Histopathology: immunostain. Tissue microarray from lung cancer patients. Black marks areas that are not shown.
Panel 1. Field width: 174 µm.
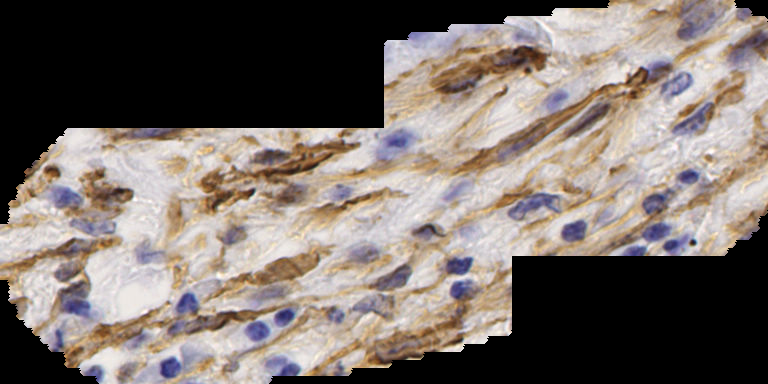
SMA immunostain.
Stromal tissue.
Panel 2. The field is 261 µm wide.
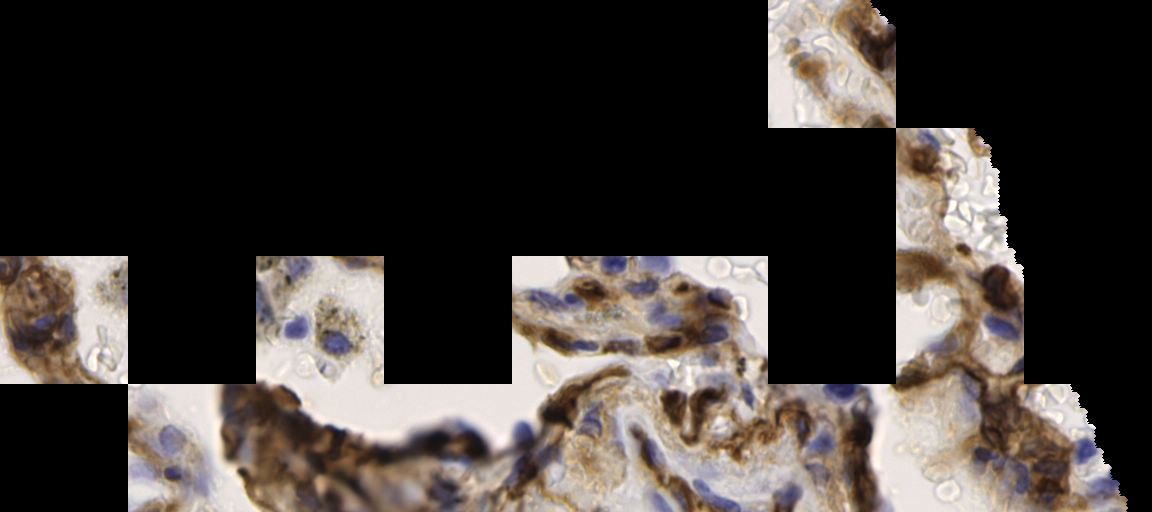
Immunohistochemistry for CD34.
Tissue type: alveolar tissue.
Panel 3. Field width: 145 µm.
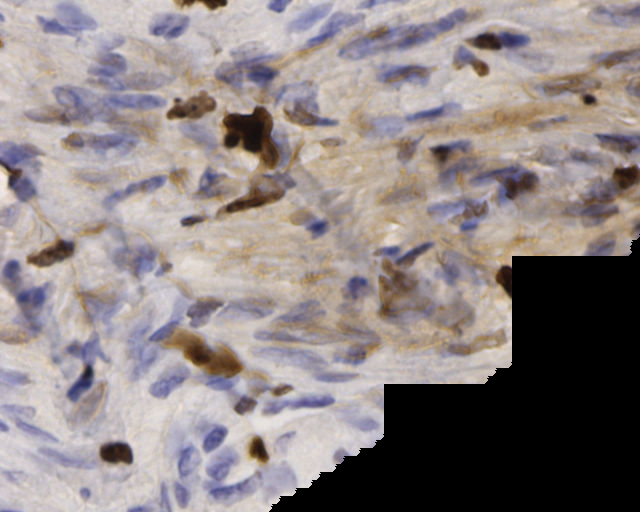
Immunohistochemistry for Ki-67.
Predominantly stromal tissue.
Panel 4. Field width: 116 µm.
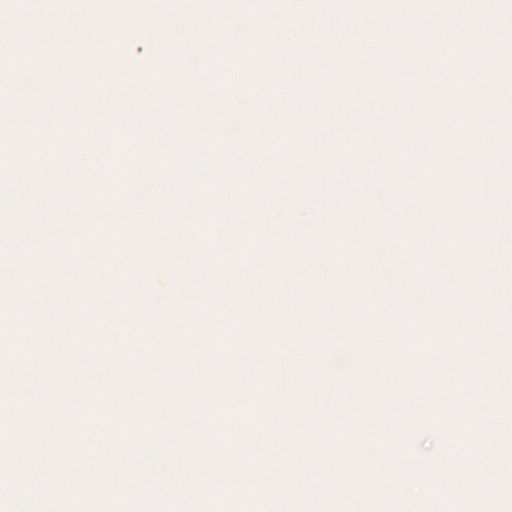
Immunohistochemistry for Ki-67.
Background.